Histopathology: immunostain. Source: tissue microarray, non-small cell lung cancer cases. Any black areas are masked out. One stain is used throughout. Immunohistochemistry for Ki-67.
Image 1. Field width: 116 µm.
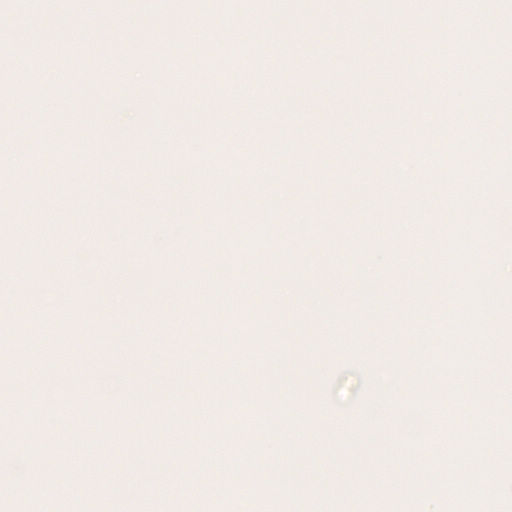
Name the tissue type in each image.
Background.
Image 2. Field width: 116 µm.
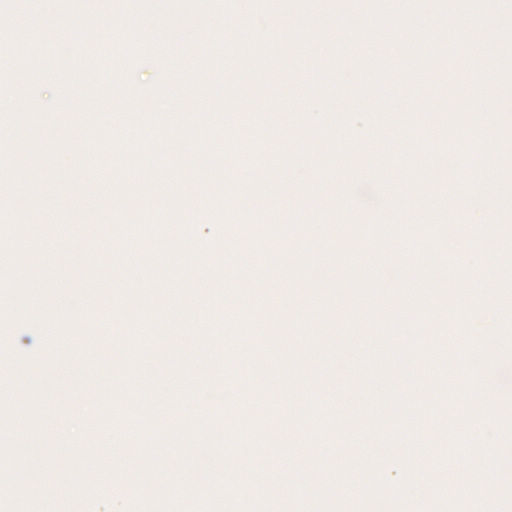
Background.